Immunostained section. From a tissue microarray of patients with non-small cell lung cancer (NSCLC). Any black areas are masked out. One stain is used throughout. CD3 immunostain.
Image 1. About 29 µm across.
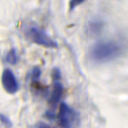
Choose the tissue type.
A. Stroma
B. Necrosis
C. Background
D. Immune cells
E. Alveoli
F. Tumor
E. Alveoli
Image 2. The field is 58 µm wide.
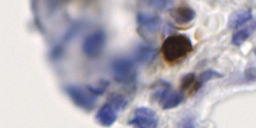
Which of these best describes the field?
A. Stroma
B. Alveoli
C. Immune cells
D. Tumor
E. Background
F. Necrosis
B. Alveoli